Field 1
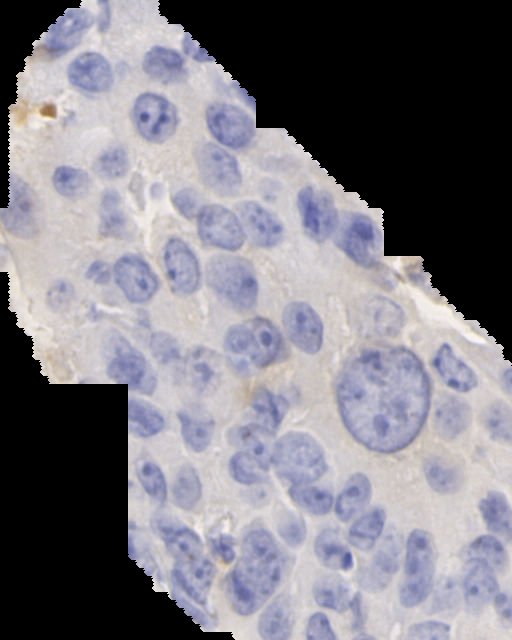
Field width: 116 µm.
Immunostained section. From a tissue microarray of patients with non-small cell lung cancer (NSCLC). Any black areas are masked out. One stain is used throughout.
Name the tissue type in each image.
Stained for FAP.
Tumor tissue.
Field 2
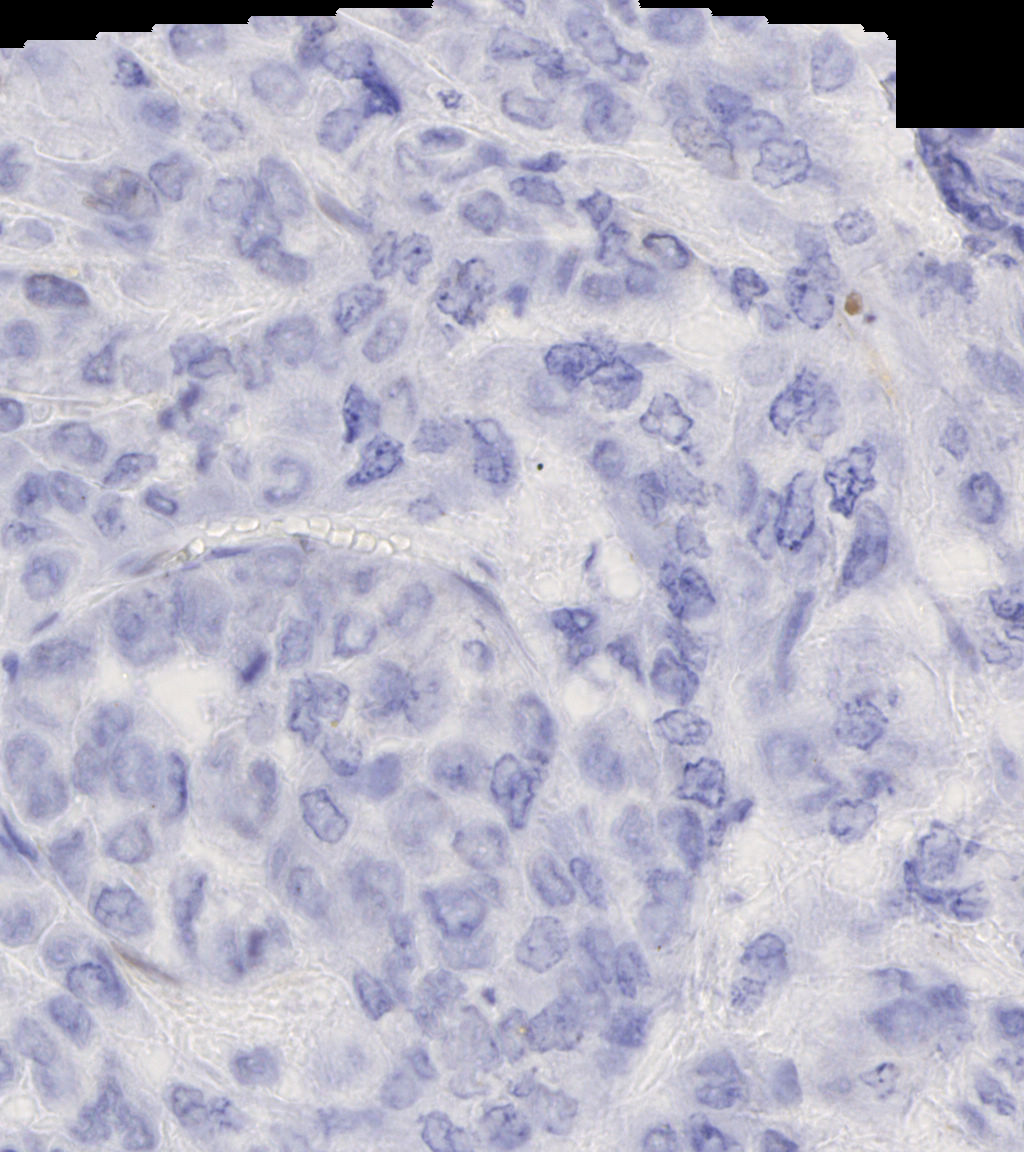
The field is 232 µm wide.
Tumor tissue.
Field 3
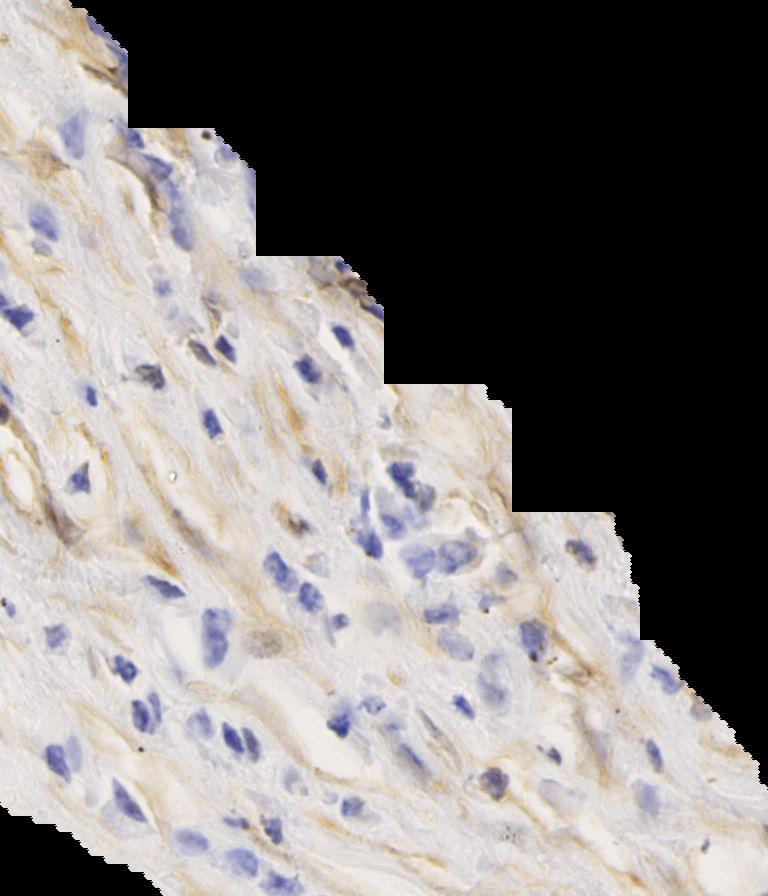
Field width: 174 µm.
Stromal tissue.